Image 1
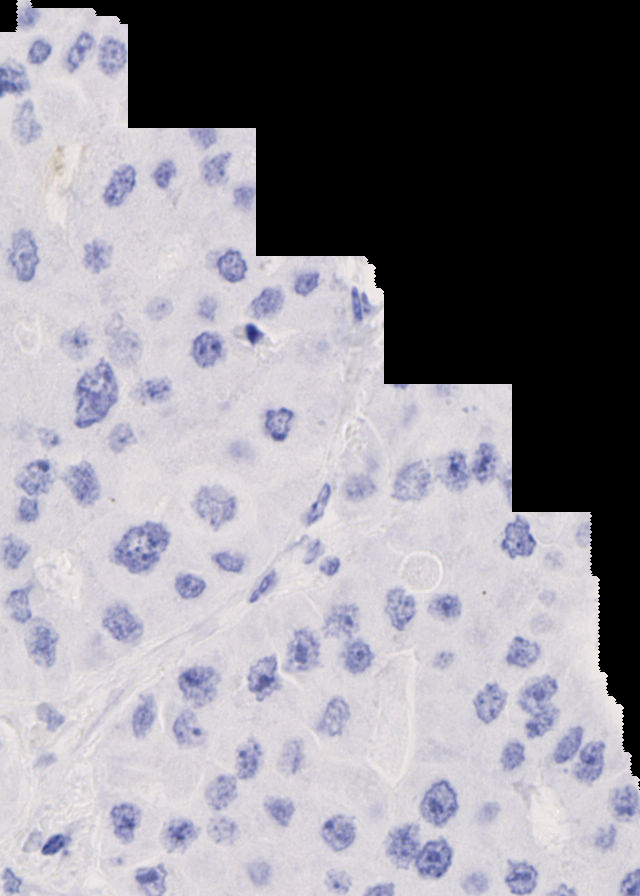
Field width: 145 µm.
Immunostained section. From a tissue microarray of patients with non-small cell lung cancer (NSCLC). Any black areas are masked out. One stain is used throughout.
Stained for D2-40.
Tissue type: tumor tissue.
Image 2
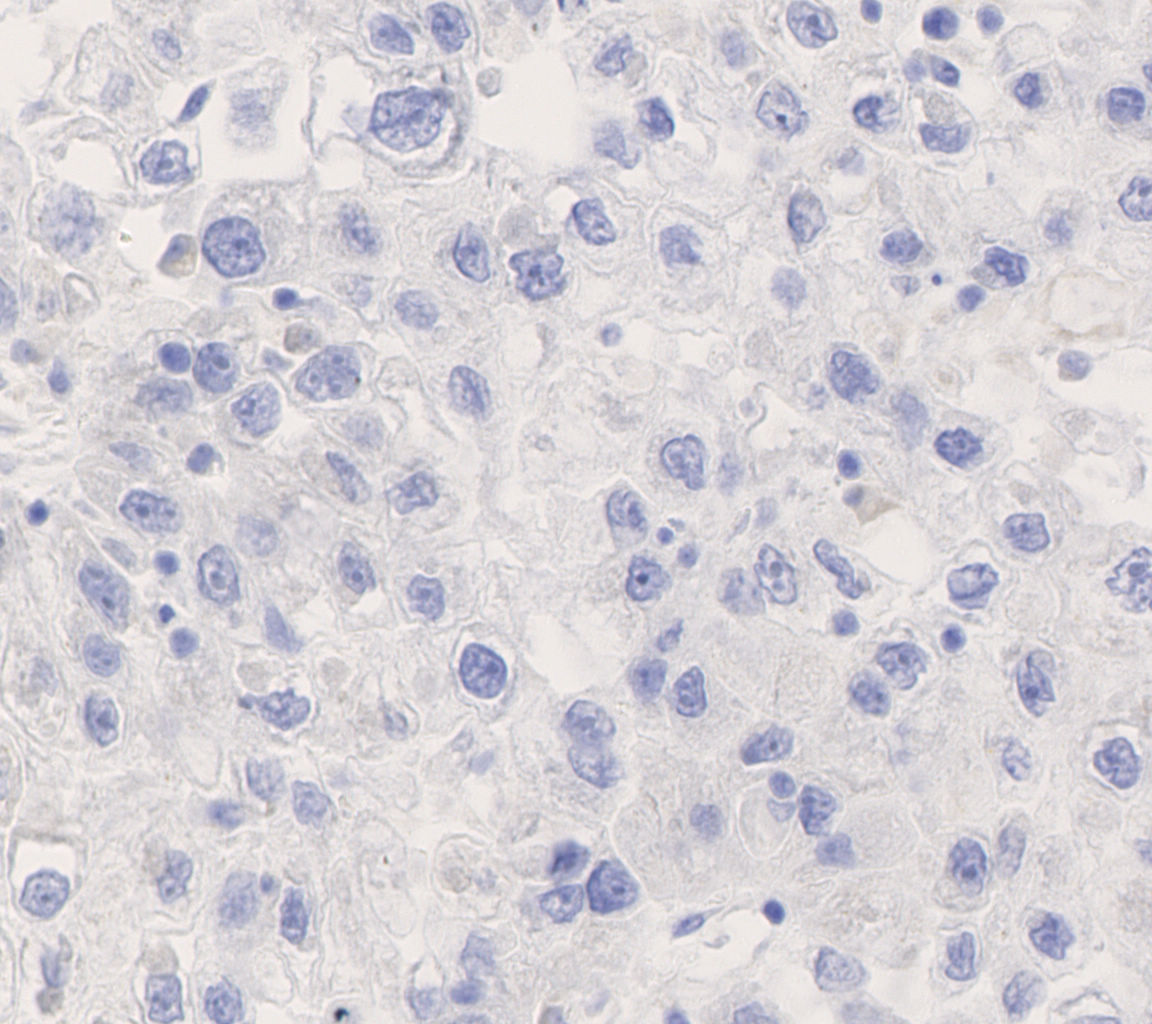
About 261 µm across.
This field shows tumor tissue.
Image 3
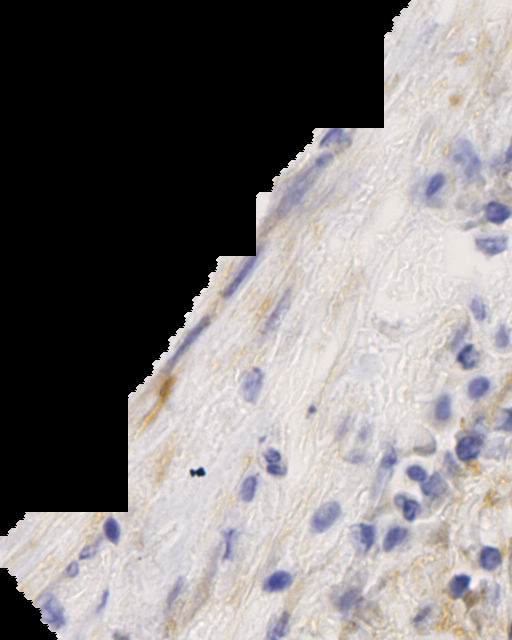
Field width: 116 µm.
Stroma.